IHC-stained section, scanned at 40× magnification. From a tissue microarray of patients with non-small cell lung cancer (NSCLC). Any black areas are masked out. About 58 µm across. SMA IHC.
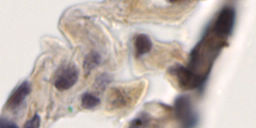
{"tissue": "alveoli"}